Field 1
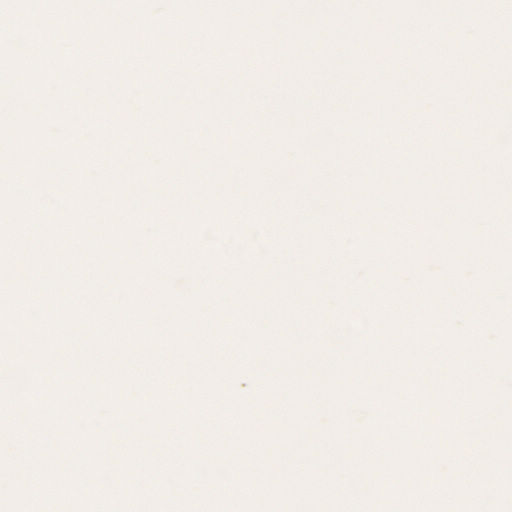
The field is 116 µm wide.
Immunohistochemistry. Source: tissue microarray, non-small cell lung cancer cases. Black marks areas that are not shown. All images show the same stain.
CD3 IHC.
Background.
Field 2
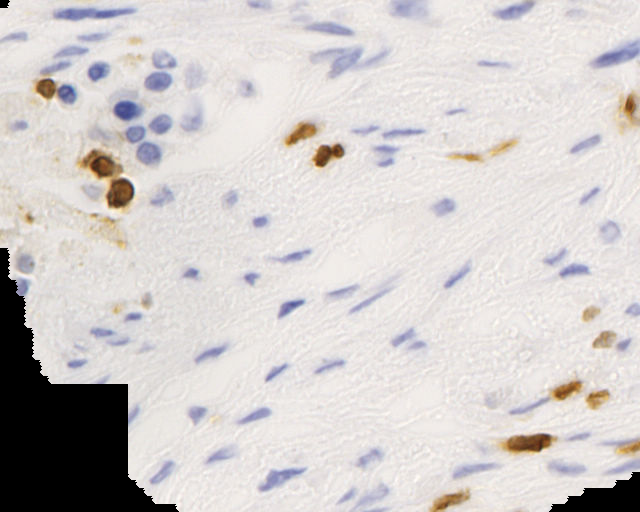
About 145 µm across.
The field consists mainly of stroma.
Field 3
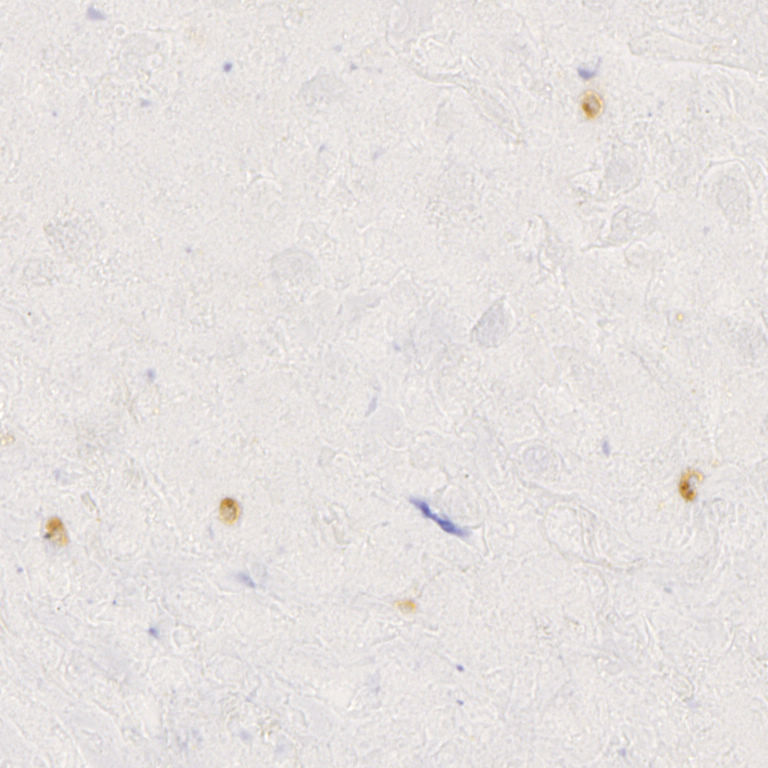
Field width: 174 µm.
Tissue type: necrosis.
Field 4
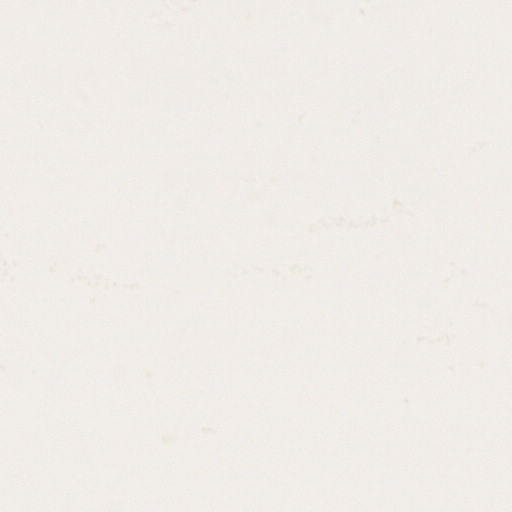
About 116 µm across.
Labeled "background".
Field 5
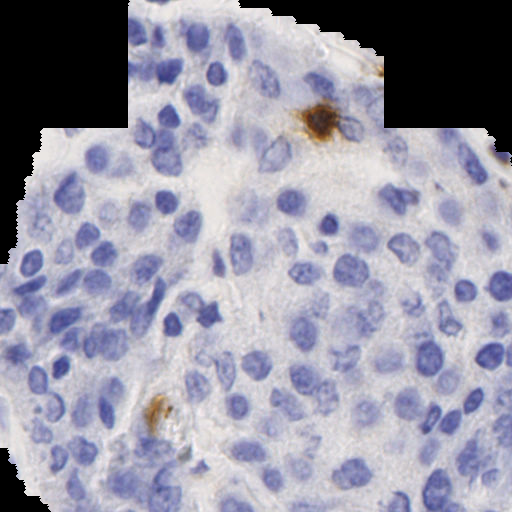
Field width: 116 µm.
Tissue type: tumor tissue.
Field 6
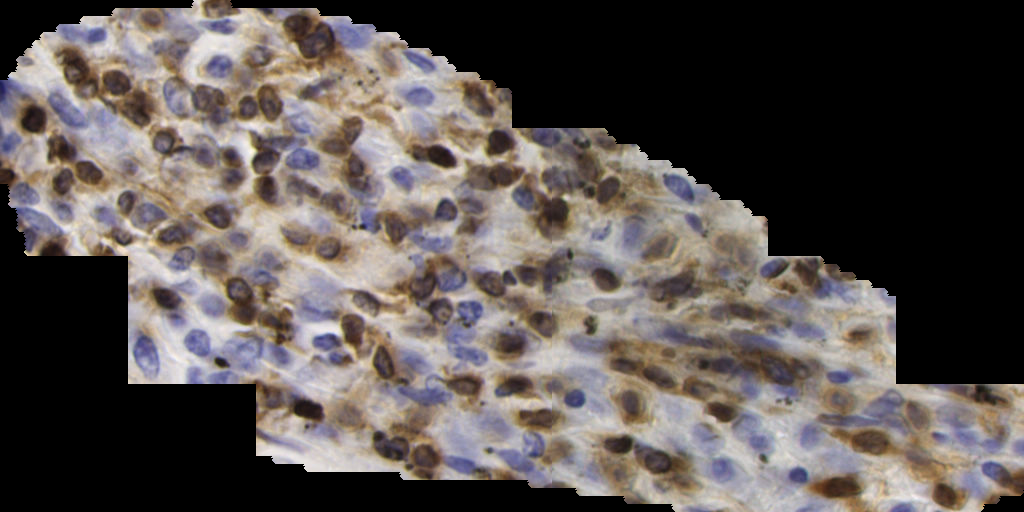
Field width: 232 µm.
This field shows immune cells.